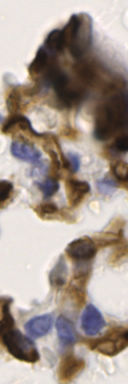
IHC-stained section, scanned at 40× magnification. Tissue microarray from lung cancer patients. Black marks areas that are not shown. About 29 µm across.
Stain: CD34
Tissue: alveoli